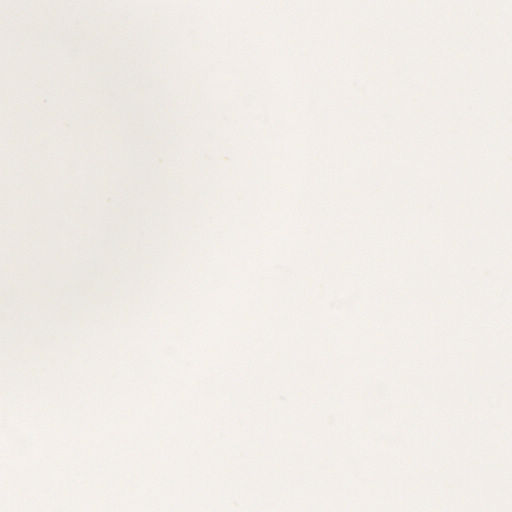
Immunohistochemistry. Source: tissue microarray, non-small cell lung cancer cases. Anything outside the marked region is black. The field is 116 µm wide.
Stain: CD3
Tissue: background